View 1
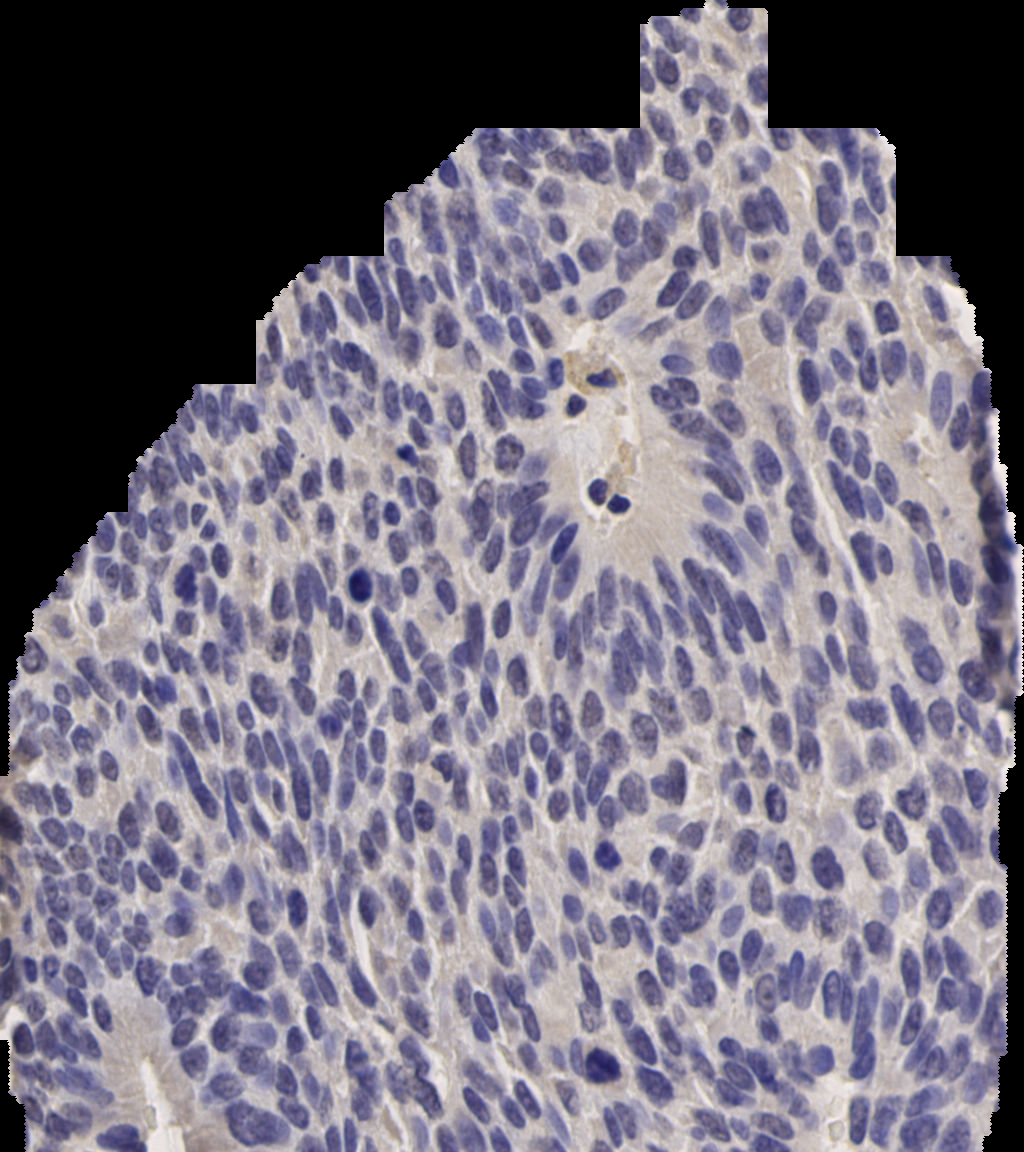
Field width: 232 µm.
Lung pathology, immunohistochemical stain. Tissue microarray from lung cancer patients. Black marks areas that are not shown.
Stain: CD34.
Predominantly tumor.
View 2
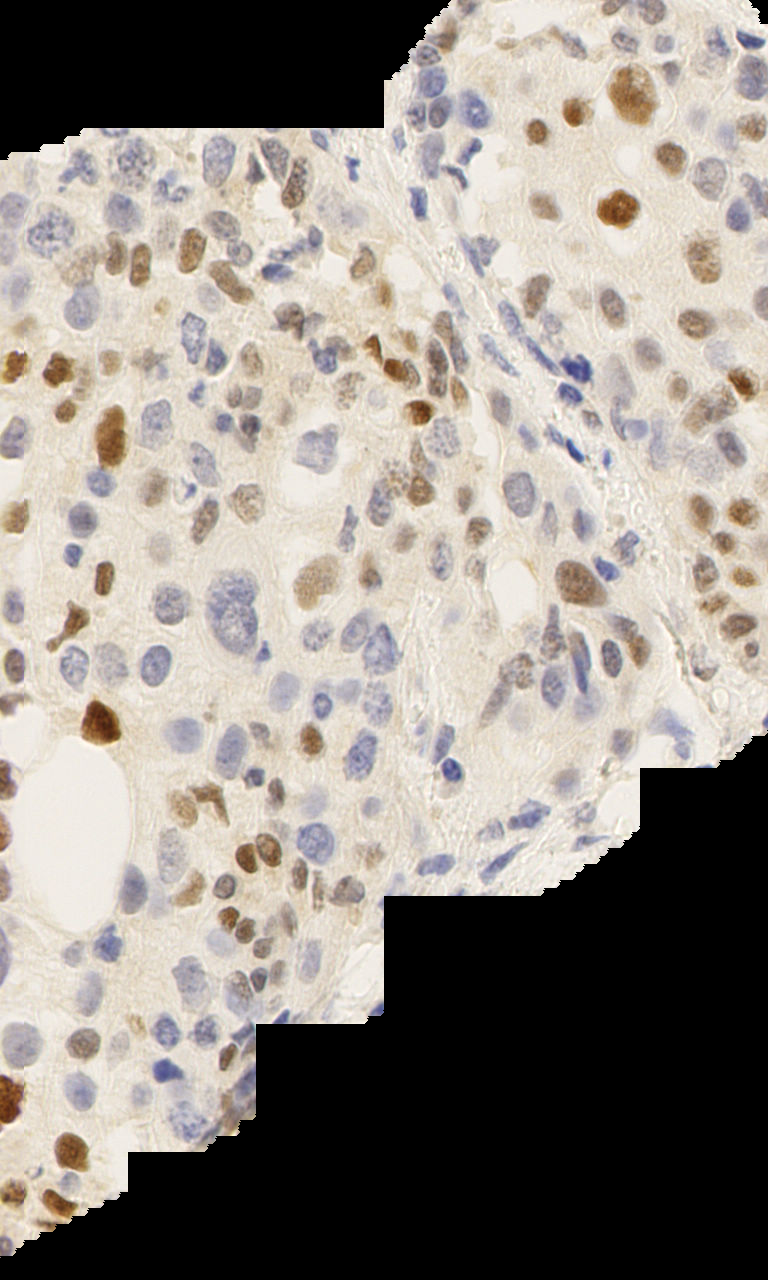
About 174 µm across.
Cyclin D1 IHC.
The region was marked as tumor.